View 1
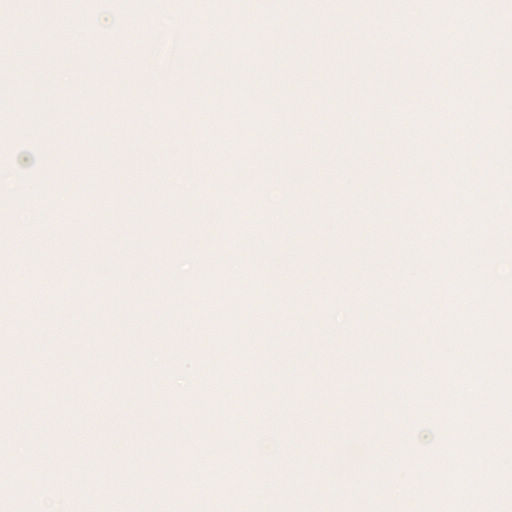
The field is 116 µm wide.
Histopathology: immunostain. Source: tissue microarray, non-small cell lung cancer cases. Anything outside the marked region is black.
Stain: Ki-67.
Labeled "background".
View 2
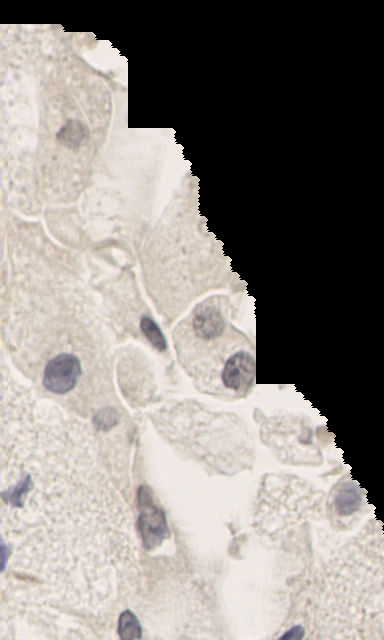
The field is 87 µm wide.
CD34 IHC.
The region was marked as tumor.
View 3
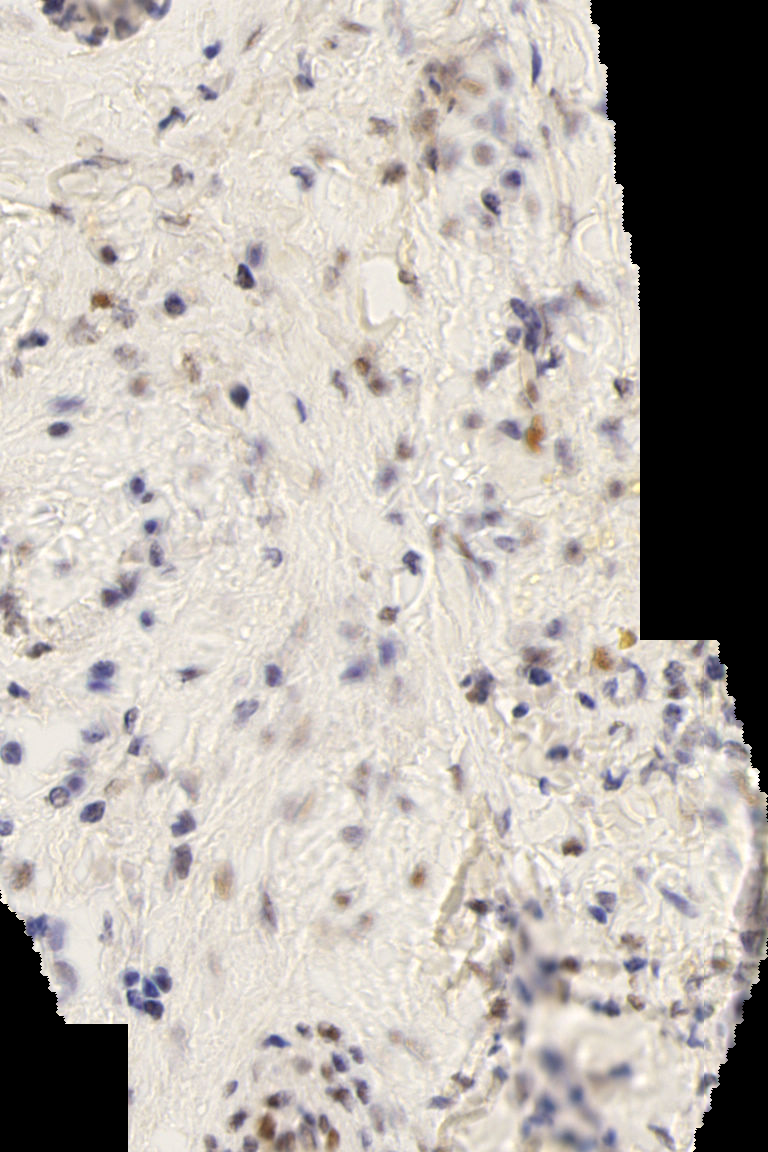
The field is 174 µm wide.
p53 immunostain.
The region was marked as stromal tissue.